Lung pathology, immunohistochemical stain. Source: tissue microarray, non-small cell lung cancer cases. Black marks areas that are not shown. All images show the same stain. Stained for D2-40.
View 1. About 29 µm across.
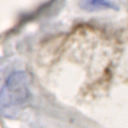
Tissue type: alveolar tissue.
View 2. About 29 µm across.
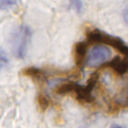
Alveolar tissue.
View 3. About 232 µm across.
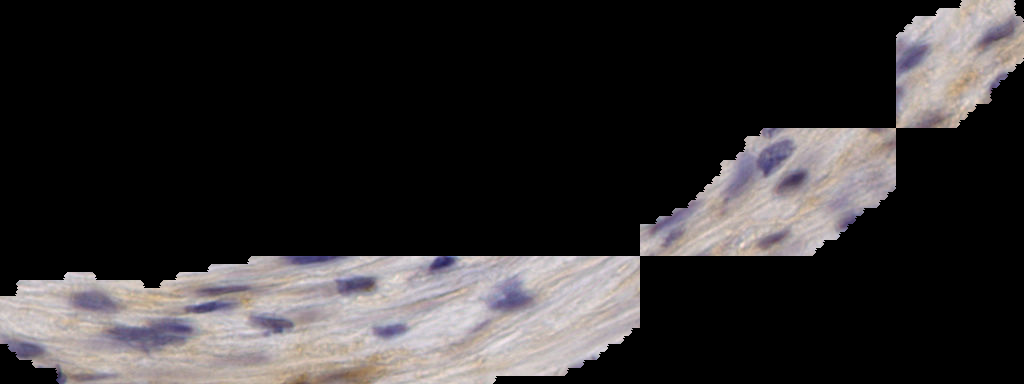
This field shows stromal tissue.